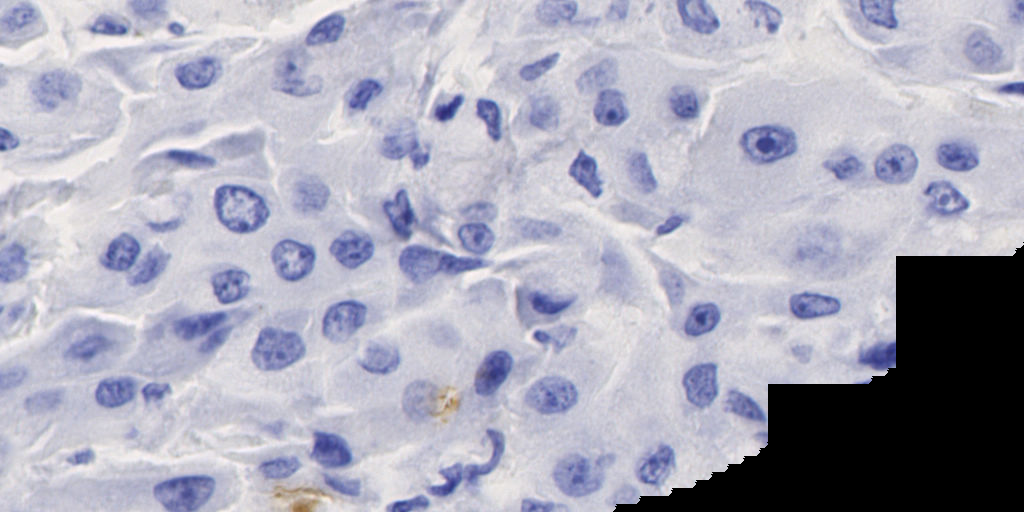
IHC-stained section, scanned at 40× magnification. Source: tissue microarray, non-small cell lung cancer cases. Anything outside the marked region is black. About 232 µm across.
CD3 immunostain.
{"tissue": "tumor"}